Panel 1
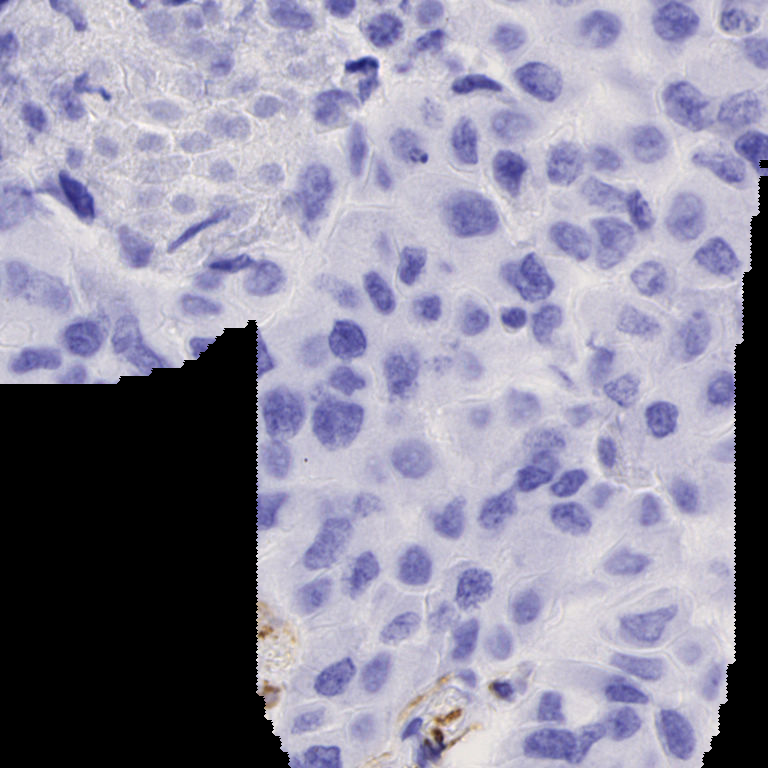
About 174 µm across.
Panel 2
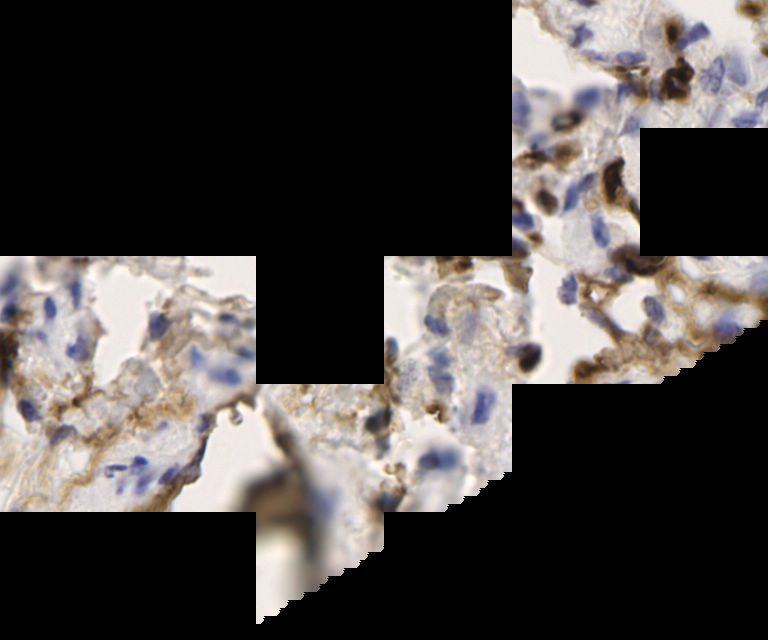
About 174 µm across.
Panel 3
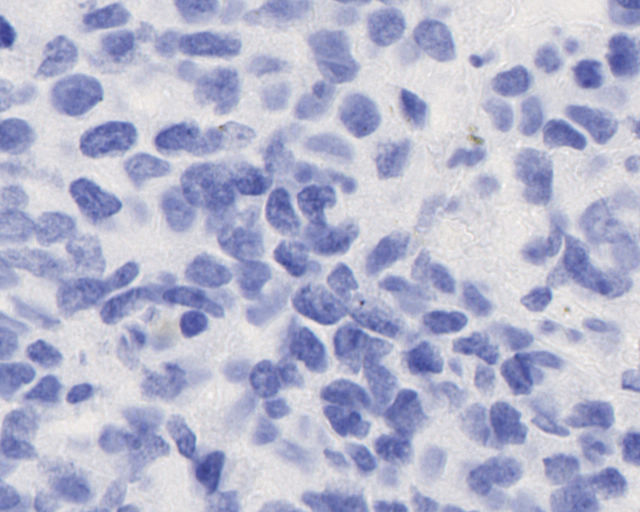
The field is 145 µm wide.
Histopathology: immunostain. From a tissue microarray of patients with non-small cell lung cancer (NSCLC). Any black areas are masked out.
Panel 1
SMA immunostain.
{"tissue": "tumor"}
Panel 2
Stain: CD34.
{"tissue": "alveoli"}
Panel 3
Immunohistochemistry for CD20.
{"tissue": "tumor"}